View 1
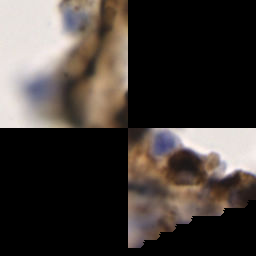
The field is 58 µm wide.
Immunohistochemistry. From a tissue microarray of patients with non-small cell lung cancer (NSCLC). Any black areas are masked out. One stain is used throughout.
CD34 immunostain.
This field shows alveoli.
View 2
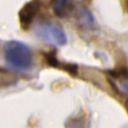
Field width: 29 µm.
Predominantly alveoli.
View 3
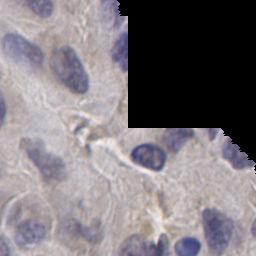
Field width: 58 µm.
The field consists mainly of tumor.
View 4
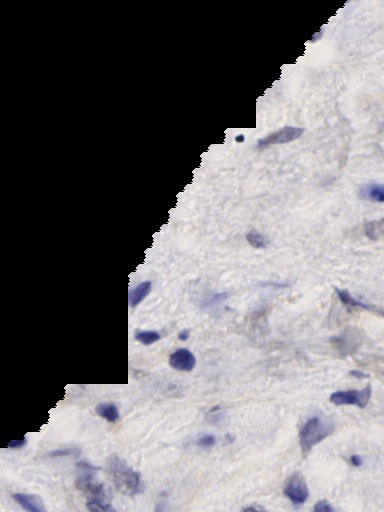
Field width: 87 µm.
Tissue type: stroma.
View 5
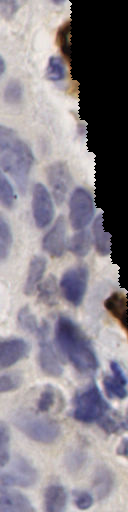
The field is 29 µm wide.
Predominantly tumor.
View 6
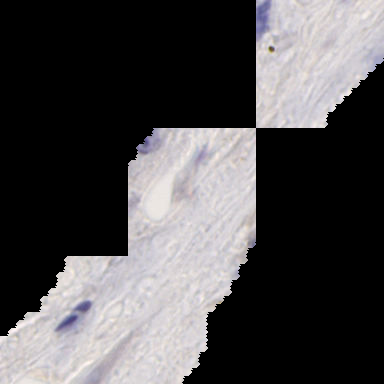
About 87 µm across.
Stroma.